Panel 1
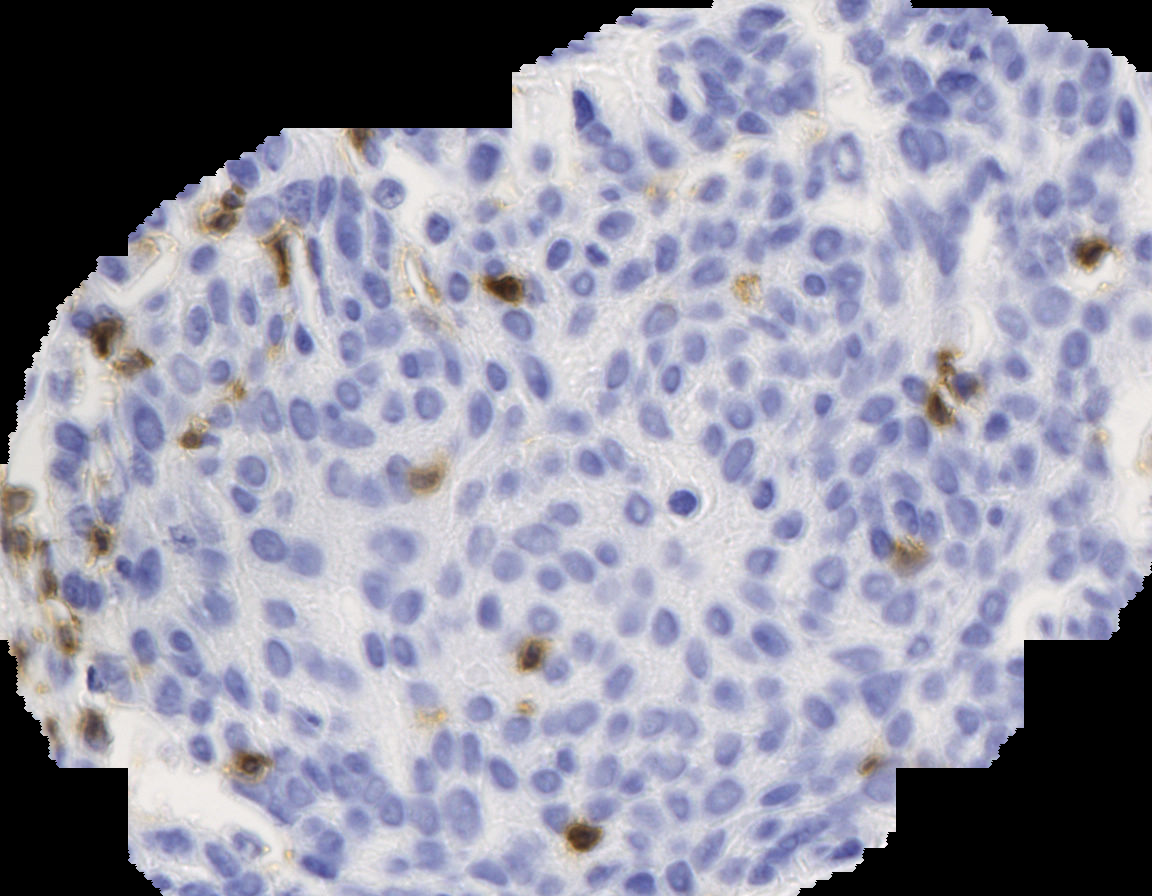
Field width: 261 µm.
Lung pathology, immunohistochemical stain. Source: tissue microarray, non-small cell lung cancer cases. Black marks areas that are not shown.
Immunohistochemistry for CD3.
The field consists mainly of tumor cells.
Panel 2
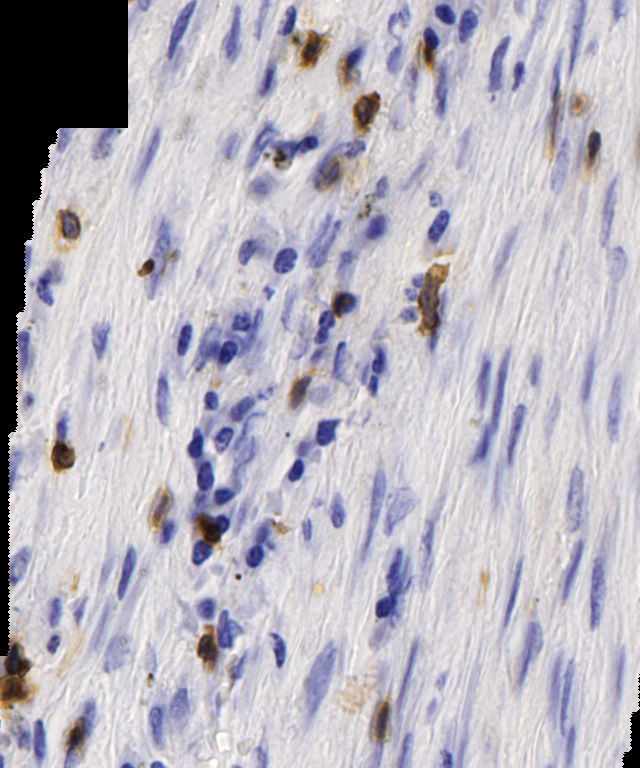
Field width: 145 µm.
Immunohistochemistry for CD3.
Stroma.
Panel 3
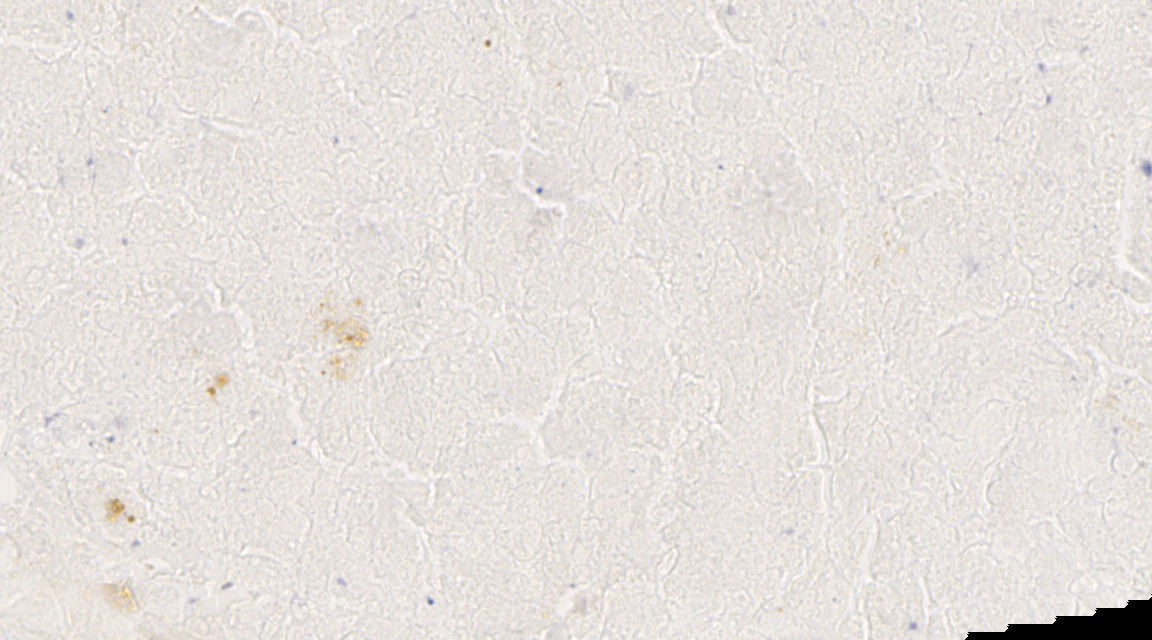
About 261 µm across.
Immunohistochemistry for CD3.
The region was marked as necrotic tissue.